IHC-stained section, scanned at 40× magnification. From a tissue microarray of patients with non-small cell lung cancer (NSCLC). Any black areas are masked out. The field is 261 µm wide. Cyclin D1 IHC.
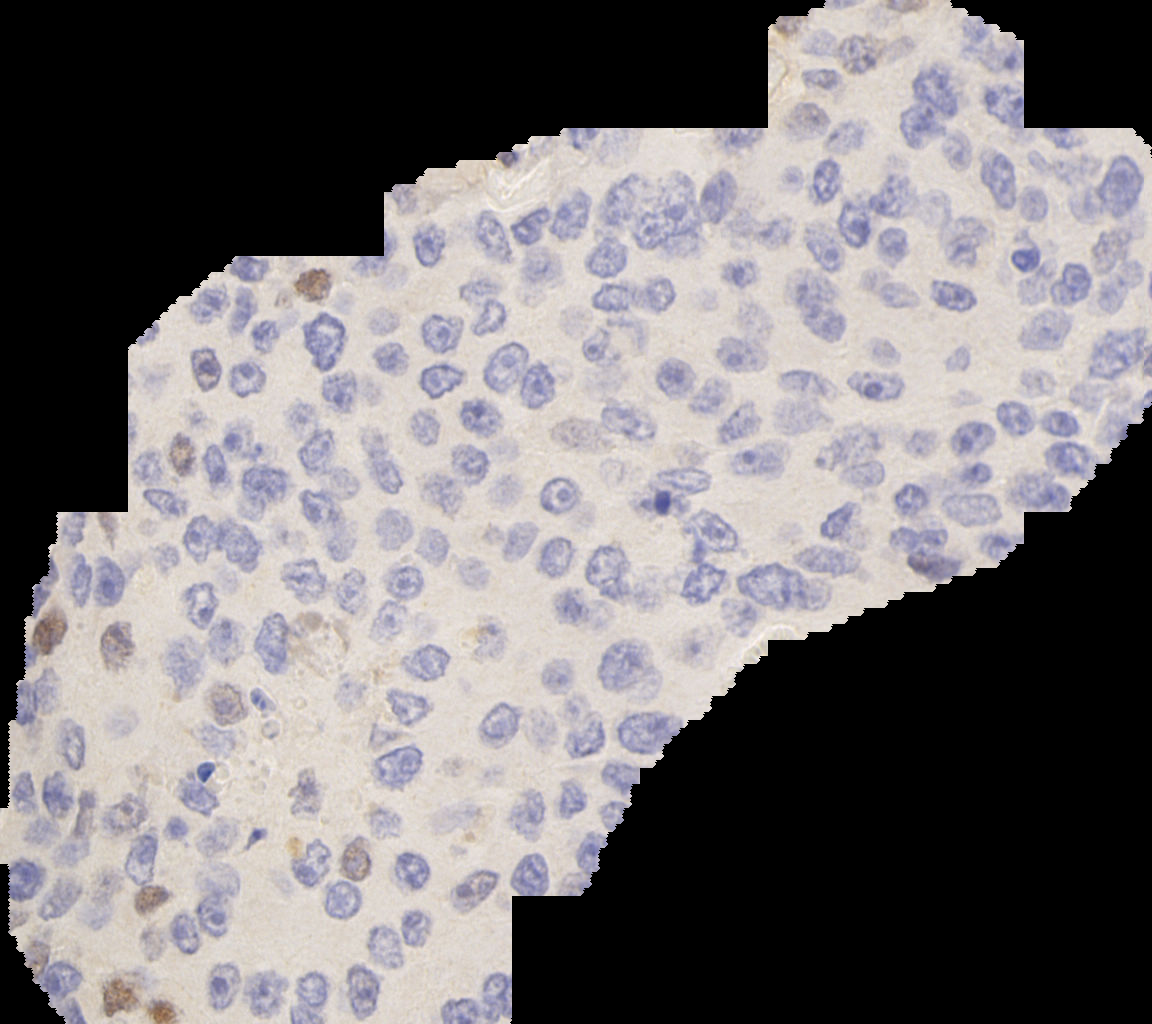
The region was marked as tumor cells.